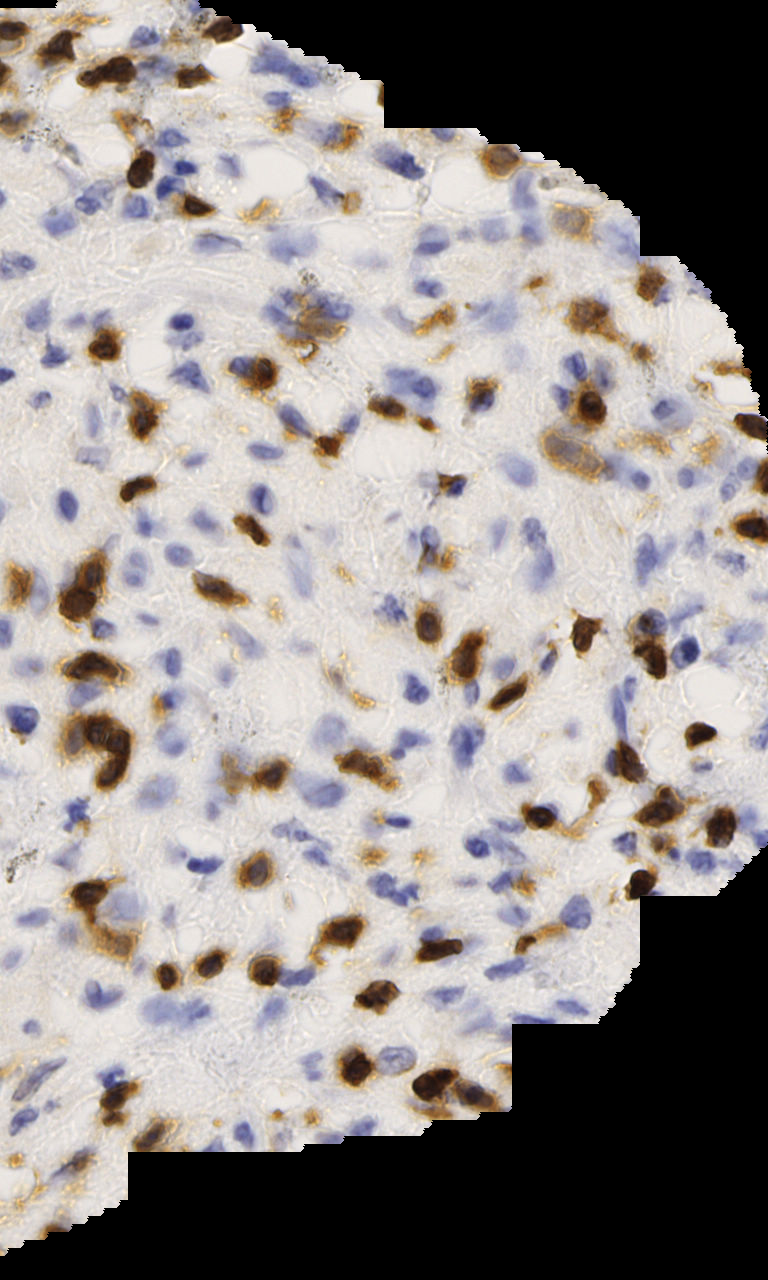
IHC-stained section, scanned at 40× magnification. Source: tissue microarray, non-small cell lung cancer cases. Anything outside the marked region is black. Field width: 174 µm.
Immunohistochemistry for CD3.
Immune cells.